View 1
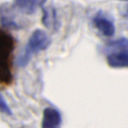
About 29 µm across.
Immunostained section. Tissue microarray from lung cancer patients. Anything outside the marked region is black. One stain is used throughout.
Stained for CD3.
Alveolar tissue.
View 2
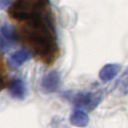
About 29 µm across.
The field consists mainly of alveolar tissue.